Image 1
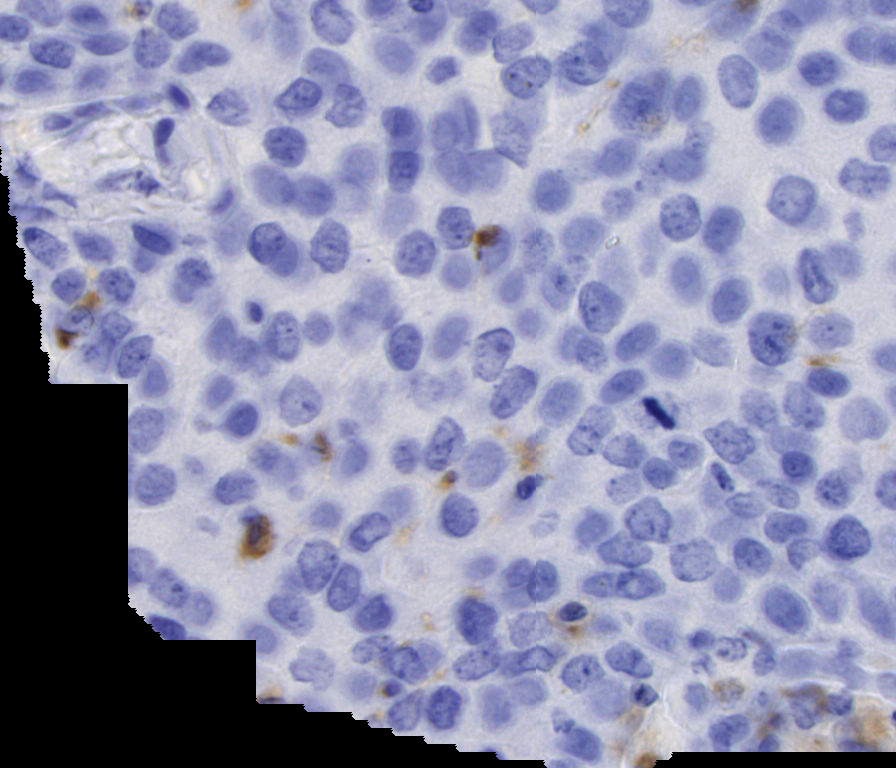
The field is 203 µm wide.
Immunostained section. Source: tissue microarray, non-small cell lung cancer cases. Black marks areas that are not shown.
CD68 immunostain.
Predominantly tumor tissue.
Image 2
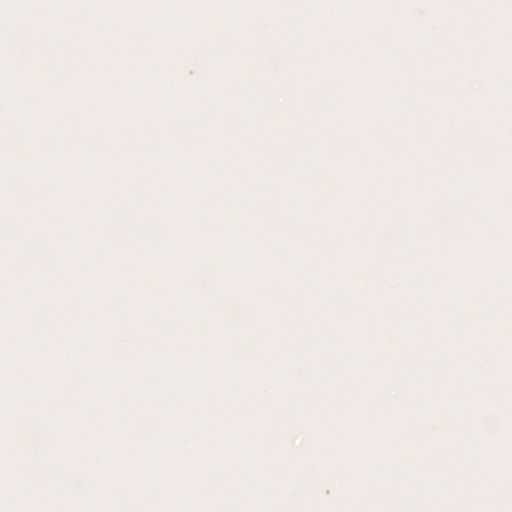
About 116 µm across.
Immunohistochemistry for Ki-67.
Labeled "background".
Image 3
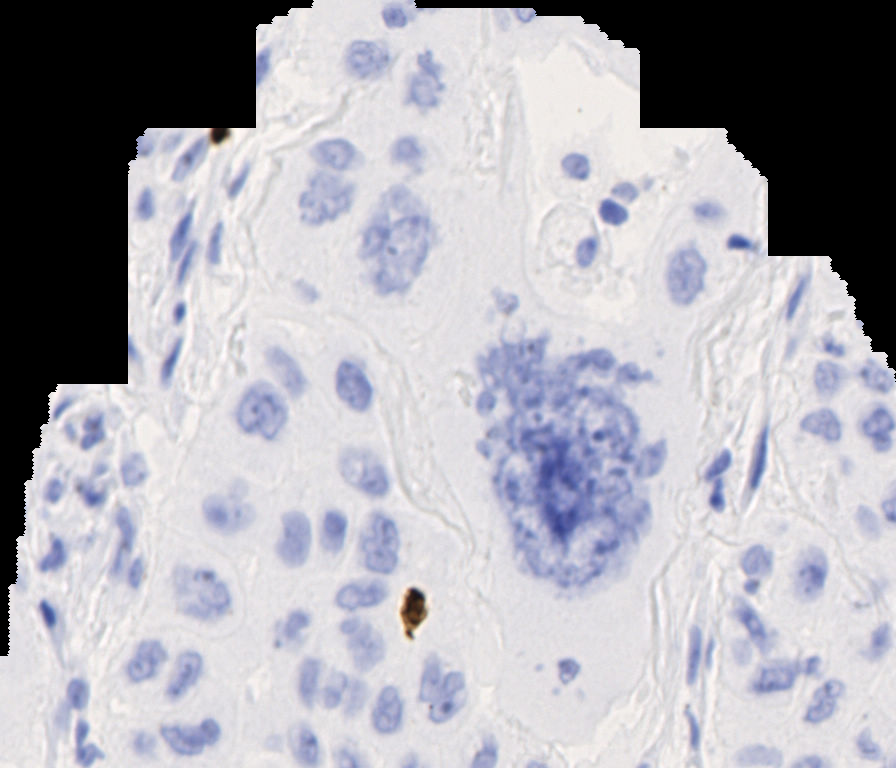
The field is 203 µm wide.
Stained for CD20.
Tissue type: tumor tissue.